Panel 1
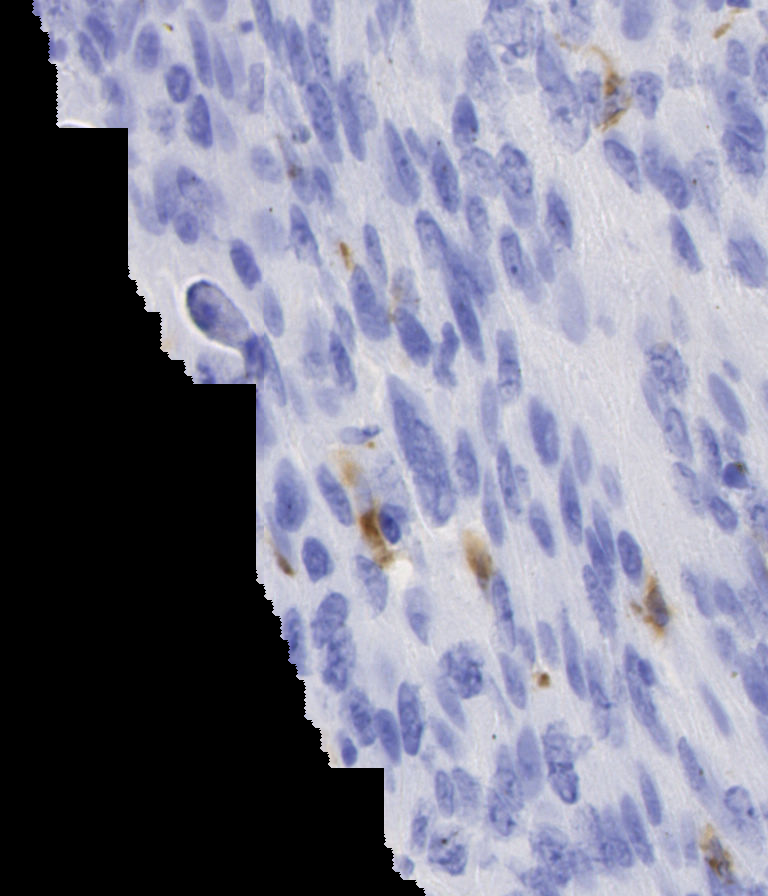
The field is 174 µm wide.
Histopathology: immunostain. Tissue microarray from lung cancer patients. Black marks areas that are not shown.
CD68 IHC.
{"tissue": "tumor"}
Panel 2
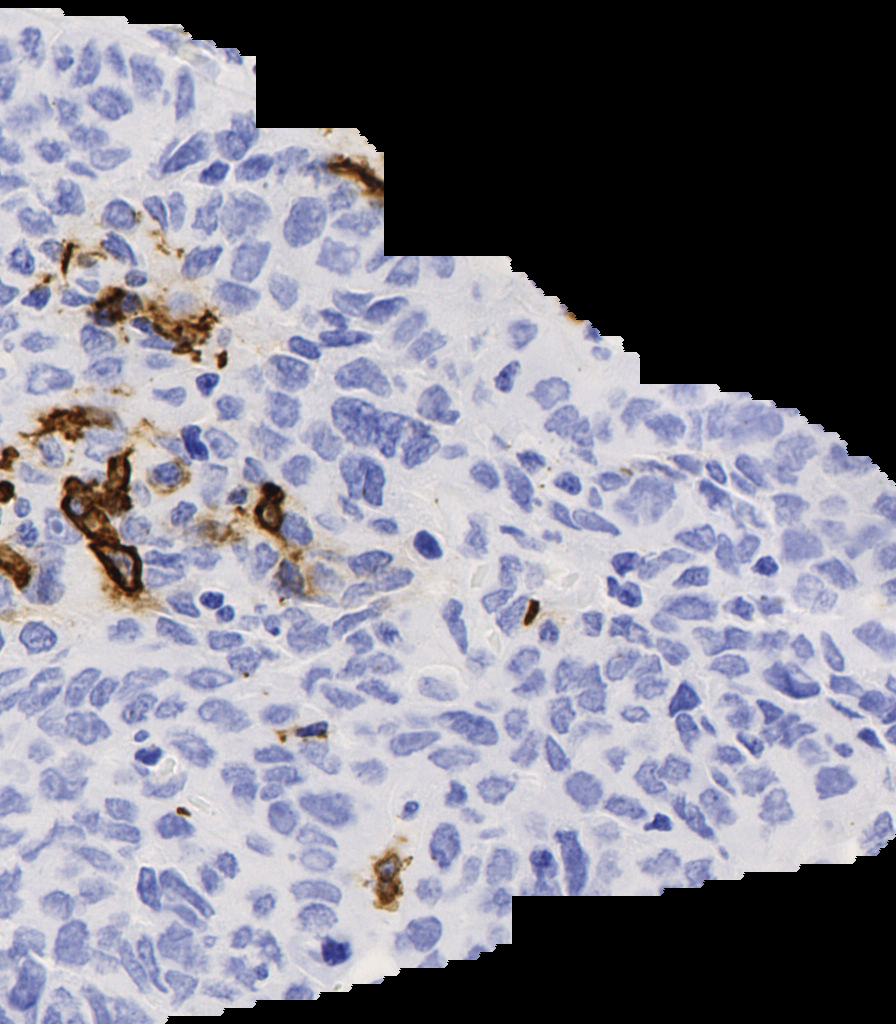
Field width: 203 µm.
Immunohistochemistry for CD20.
{"tissue": "tumor"}